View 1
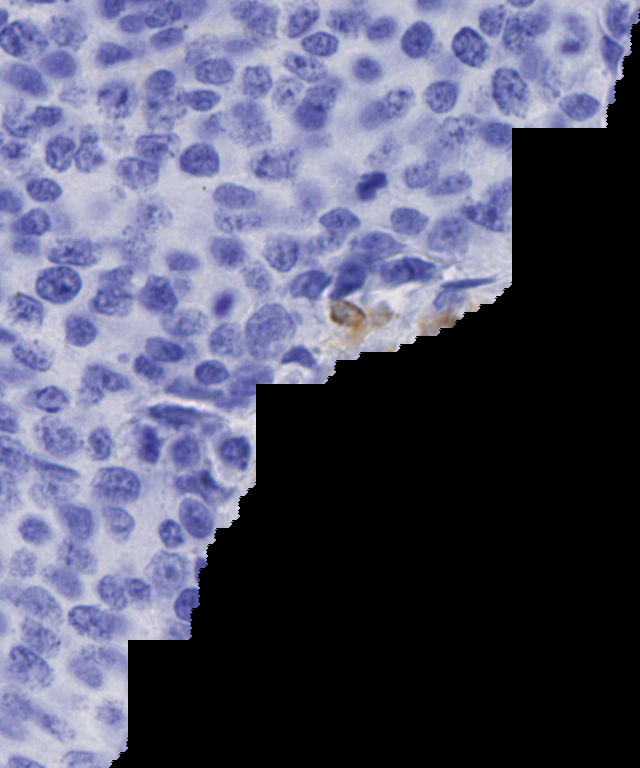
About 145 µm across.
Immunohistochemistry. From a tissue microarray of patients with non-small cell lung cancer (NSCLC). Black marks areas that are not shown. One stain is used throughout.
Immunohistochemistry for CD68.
Predominantly tumor.
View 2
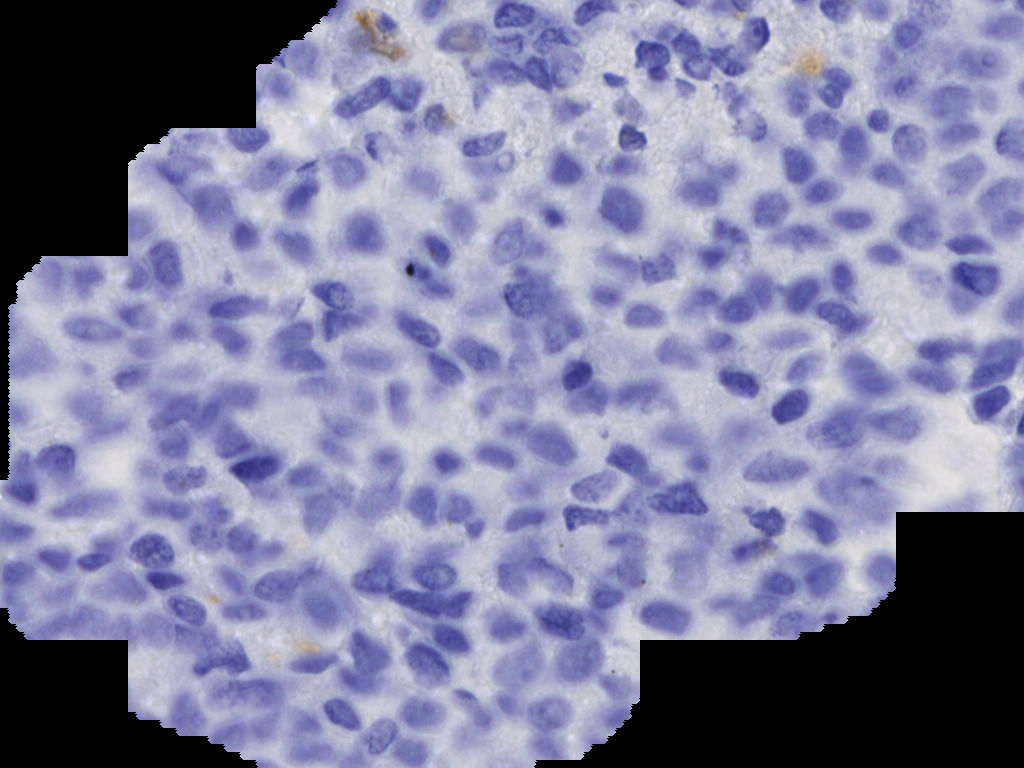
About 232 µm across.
Tissue type: tumor.
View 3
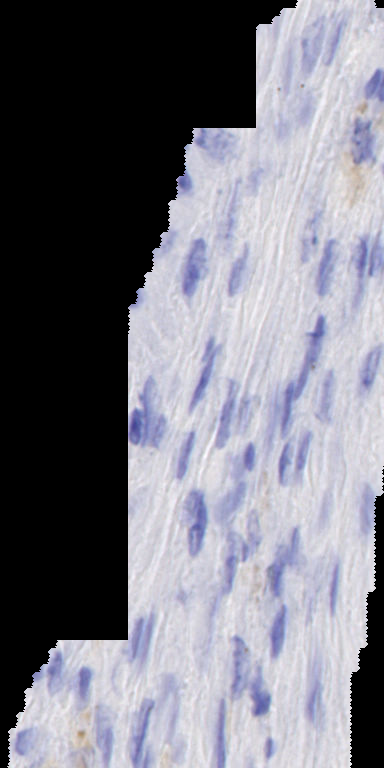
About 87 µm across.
The region was marked as stroma.